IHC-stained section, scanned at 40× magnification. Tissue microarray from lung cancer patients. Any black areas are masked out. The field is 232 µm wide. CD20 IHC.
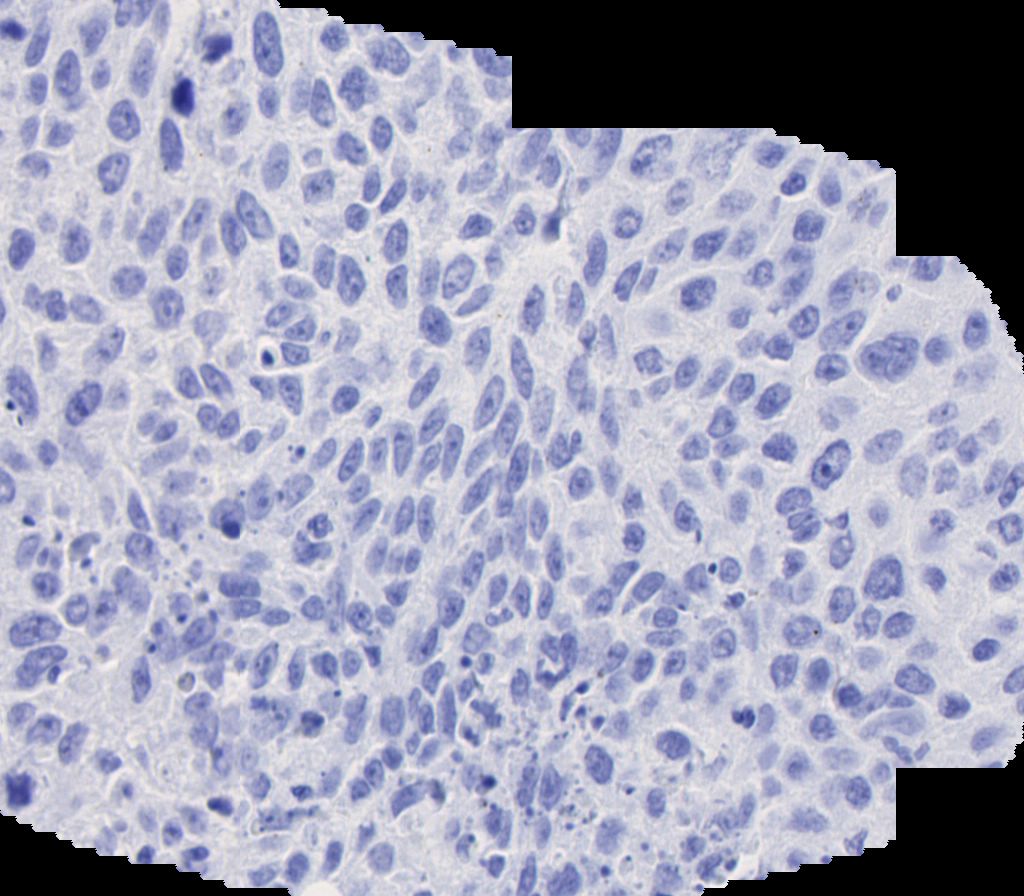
The field consists mainly of tumor.